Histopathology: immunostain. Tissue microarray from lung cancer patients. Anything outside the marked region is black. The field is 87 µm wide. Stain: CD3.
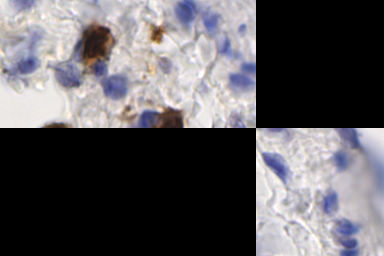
Tissue type: alveoli.